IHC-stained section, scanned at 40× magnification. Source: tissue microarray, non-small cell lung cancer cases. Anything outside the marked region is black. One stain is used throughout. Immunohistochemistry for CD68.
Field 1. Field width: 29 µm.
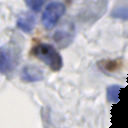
Tissue: alveoli
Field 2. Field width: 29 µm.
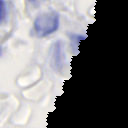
Tissue: alveoli